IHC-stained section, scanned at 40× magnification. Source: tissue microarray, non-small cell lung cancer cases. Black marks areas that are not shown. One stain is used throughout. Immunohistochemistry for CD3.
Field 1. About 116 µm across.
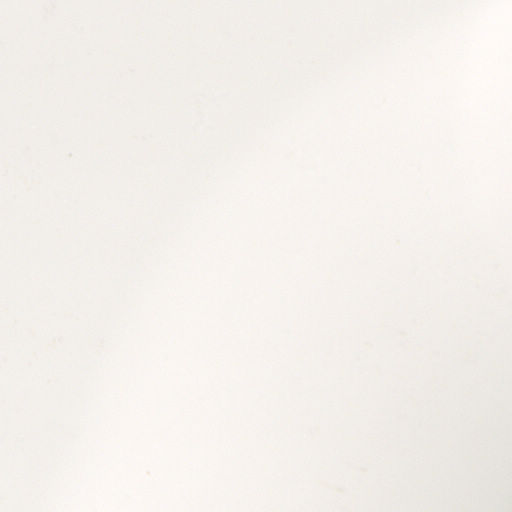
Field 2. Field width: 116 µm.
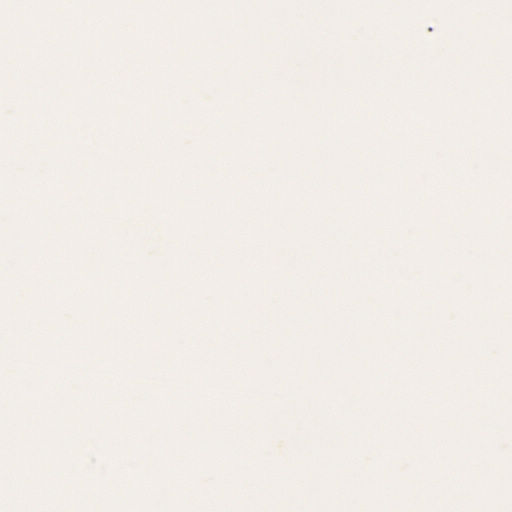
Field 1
Tissue type: background.
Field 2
Background.